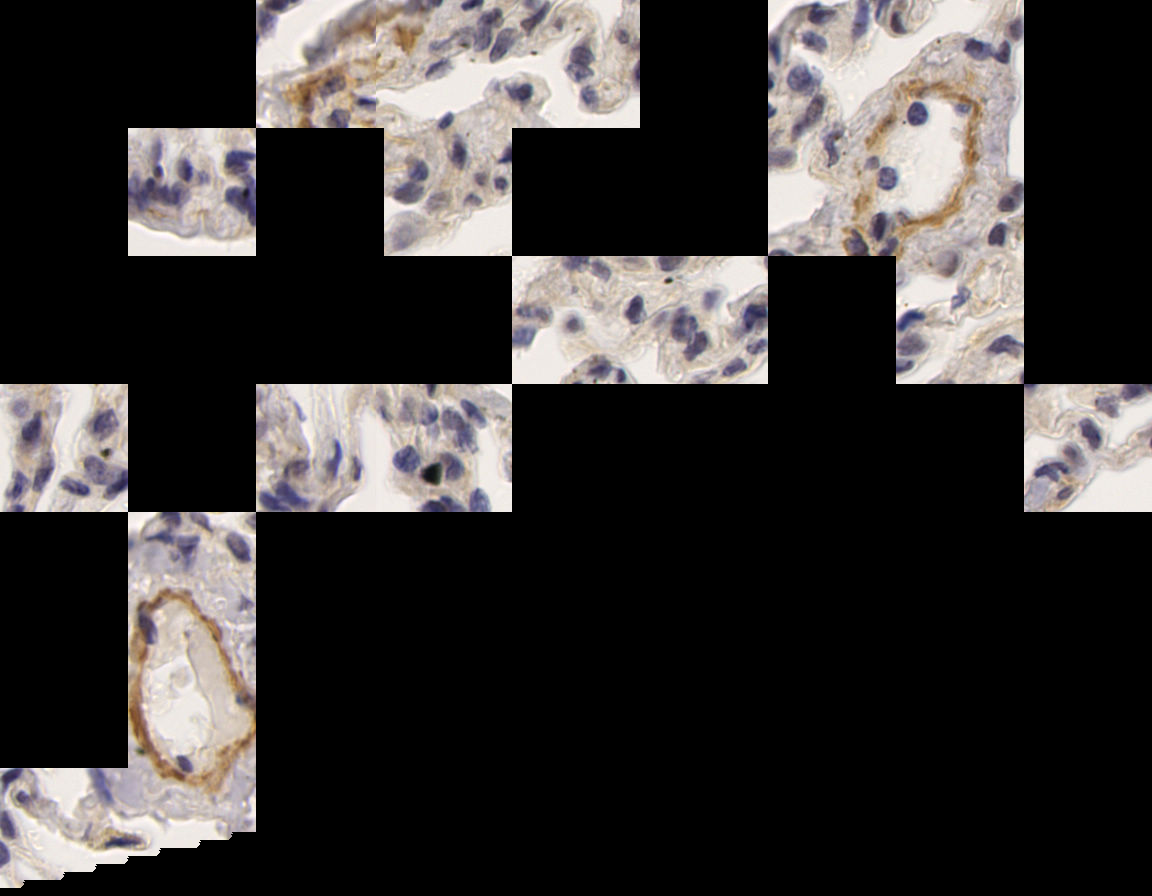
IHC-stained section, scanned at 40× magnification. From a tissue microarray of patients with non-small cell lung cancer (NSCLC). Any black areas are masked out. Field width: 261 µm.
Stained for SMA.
This field shows alveoli.